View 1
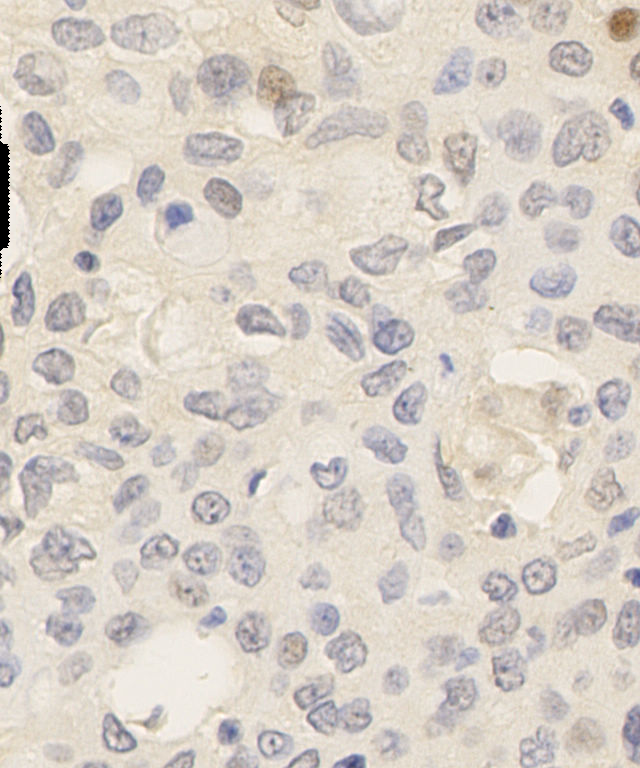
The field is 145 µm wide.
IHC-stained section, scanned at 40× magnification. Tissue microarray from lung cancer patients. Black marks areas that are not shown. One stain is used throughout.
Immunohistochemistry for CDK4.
Tissue type: tumor.
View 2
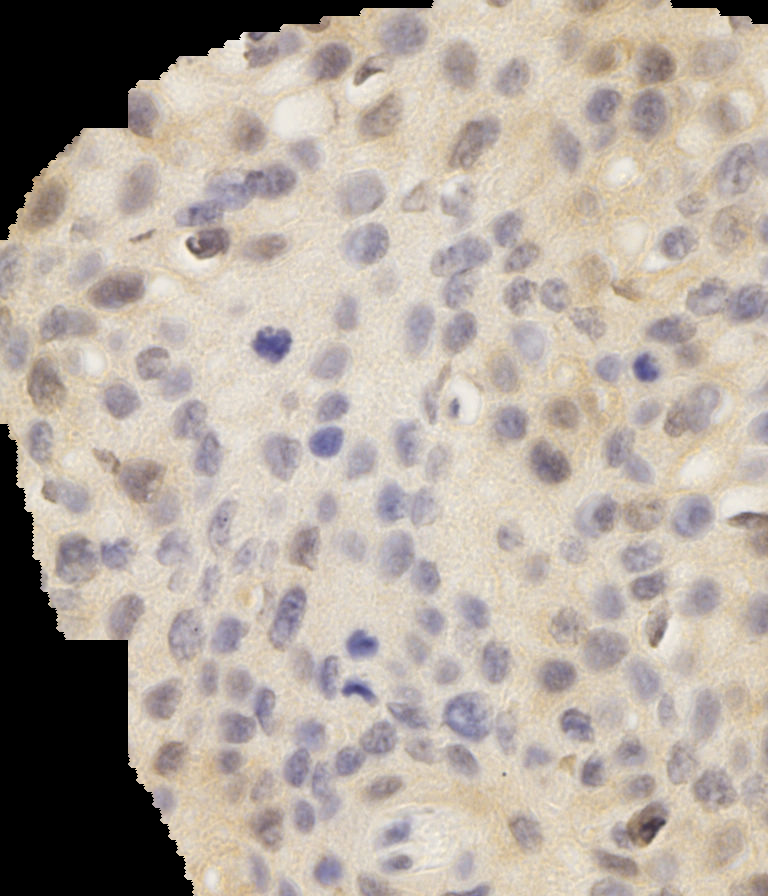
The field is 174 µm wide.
This field shows tumor.
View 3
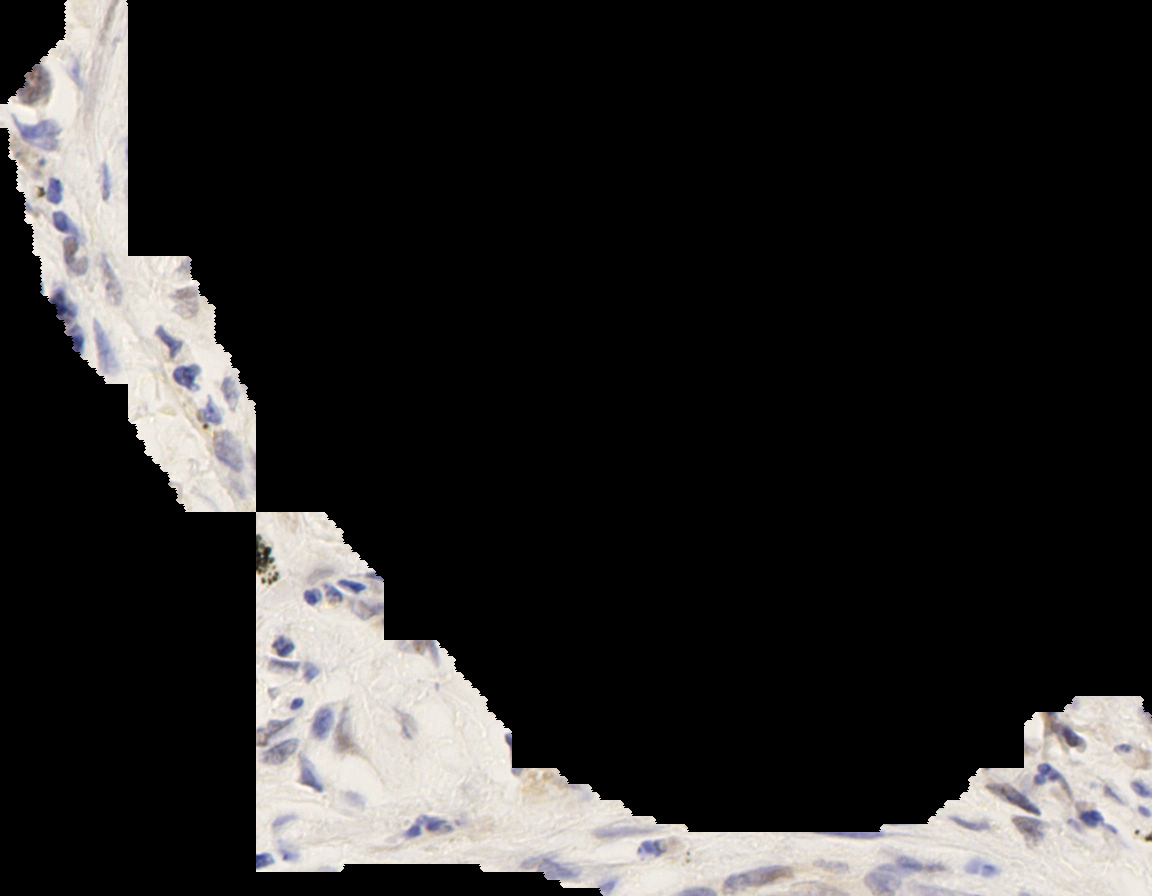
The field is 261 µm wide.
The region was marked as stromal tissue.